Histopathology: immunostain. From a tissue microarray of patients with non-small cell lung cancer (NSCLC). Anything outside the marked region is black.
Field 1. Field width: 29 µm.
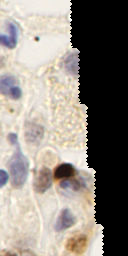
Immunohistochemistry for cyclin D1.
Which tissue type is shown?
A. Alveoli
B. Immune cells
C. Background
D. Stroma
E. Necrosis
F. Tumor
A. Alveoli
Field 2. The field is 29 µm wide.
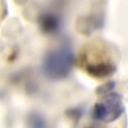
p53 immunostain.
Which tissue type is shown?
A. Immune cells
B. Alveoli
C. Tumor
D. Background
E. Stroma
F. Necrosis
B. Alveoli